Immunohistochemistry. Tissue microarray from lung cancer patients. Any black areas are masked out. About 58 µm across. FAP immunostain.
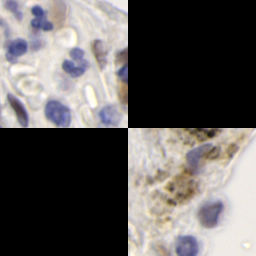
{"tissue": "alveoli"}